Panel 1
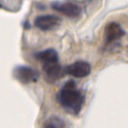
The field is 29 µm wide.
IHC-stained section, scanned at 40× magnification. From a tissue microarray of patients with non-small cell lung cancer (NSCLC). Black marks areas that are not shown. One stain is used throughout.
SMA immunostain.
Alveolar tissue.
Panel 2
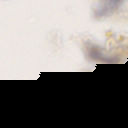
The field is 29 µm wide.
Alveolar tissue.
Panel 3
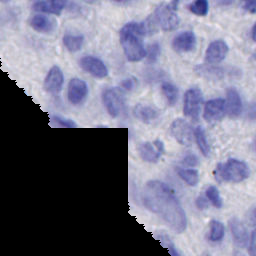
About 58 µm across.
Predominantly tumor.
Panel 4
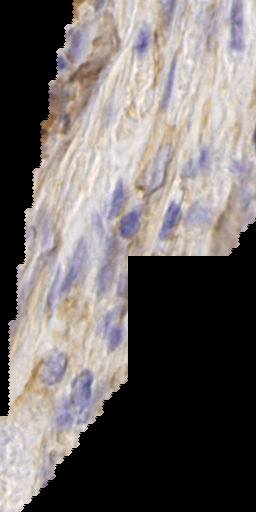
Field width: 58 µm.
Stromal tissue.
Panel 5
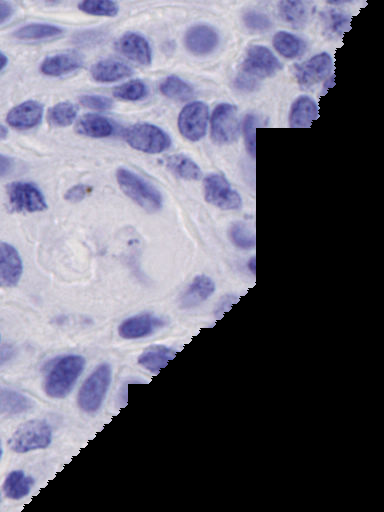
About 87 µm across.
Predominantly tumor.
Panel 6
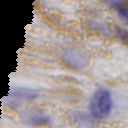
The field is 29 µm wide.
Tissue type: stromal tissue.